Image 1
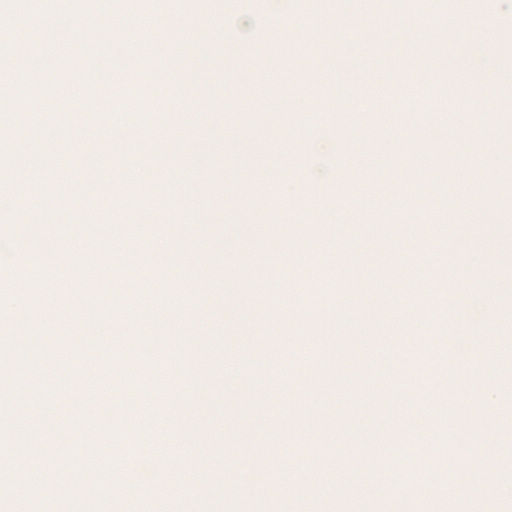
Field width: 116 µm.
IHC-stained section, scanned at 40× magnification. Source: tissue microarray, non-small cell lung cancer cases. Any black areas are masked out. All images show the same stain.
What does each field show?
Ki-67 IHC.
Background.
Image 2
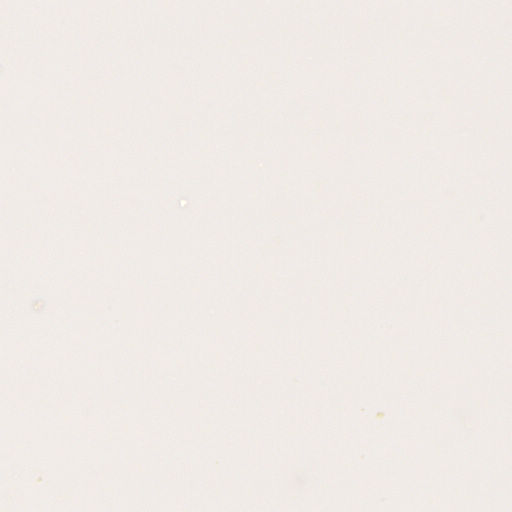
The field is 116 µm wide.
Background.